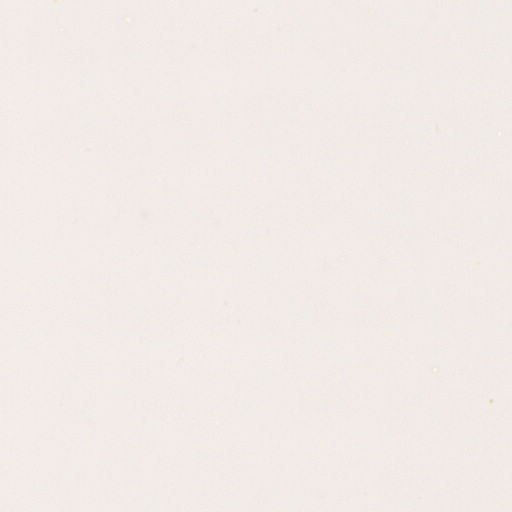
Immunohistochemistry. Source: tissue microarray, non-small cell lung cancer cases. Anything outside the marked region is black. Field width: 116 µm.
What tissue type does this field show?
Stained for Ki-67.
Background.